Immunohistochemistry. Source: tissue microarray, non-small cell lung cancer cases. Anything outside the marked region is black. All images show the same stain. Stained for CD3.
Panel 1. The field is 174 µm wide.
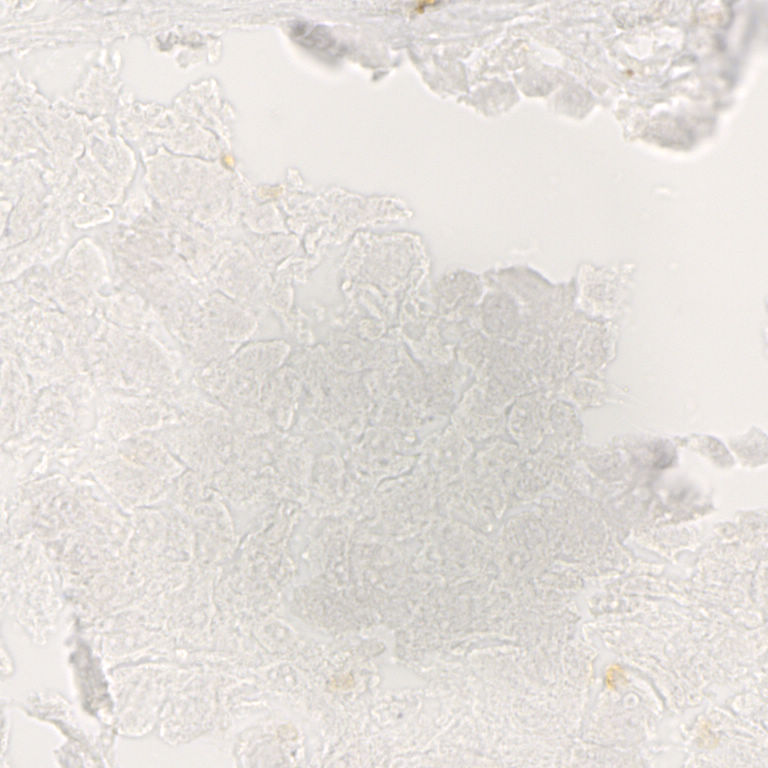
The field consists mainly of necrosis.
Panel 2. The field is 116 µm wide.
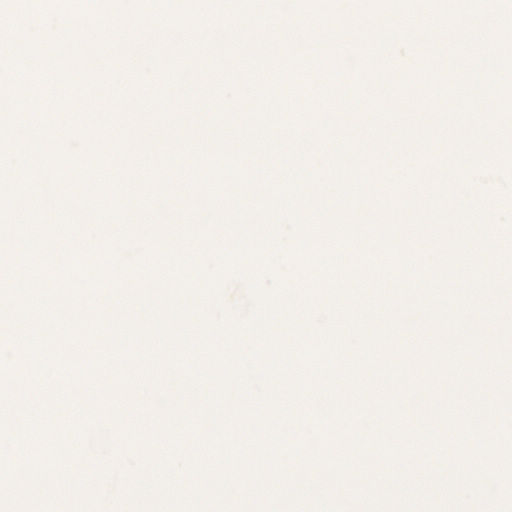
Background.